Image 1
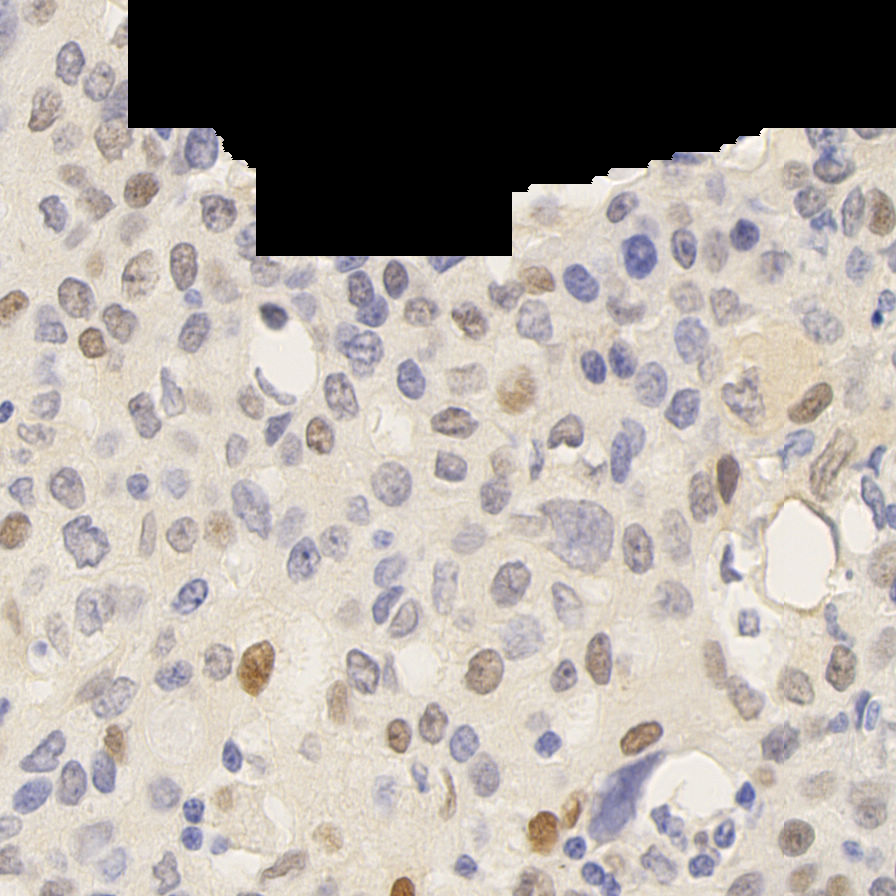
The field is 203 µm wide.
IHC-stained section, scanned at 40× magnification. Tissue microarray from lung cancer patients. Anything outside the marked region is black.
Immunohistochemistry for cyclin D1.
The region was marked as tumor.
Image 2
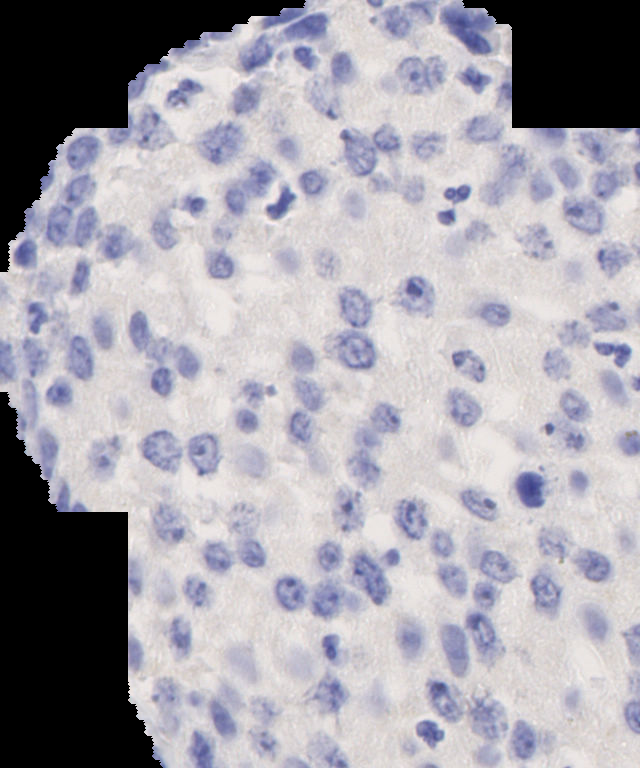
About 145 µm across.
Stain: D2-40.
This field shows tumor.